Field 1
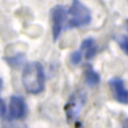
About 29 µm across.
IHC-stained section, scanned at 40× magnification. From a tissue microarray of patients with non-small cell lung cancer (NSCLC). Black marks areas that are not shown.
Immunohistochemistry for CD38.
The region was marked as alveolar tissue.
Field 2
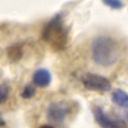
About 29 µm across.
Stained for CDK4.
Tissue type: alveolar tissue.